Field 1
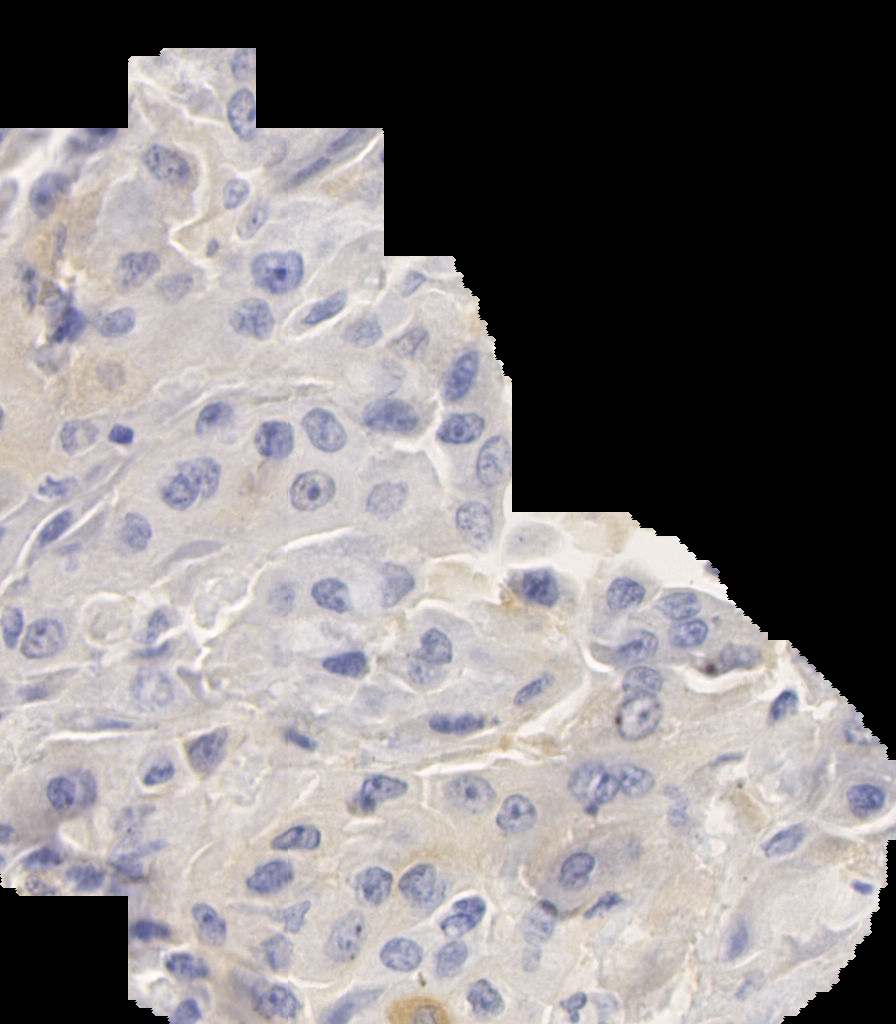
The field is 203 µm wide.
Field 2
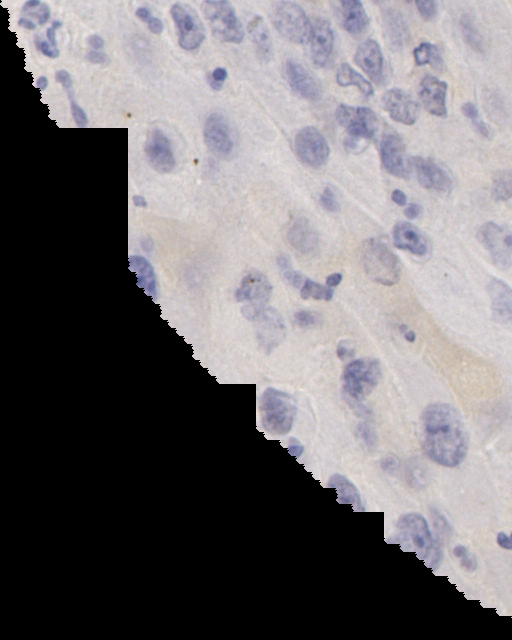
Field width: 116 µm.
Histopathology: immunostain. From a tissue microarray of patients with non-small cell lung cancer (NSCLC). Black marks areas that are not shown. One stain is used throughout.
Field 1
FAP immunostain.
{"tissue": "tumor"}
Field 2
{"tissue": "tumor"}